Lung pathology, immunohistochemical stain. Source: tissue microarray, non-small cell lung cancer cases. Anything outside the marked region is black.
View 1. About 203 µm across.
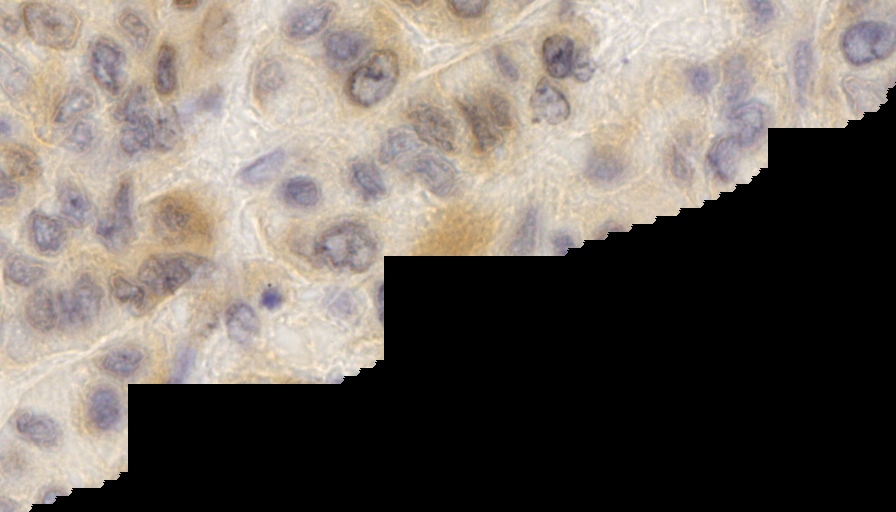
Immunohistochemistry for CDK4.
{"tissue": "tumor"}
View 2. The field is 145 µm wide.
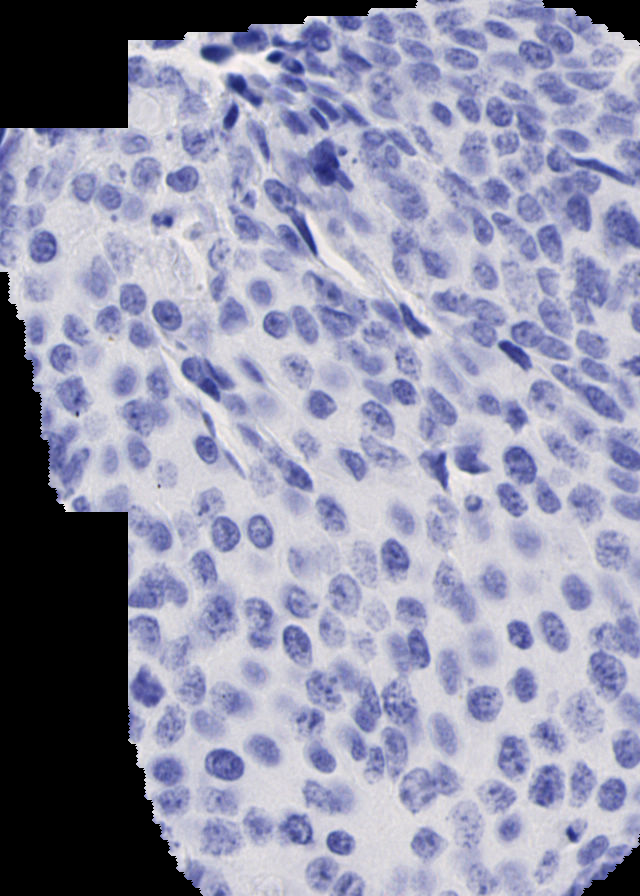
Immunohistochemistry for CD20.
{"tissue": "tumor"}
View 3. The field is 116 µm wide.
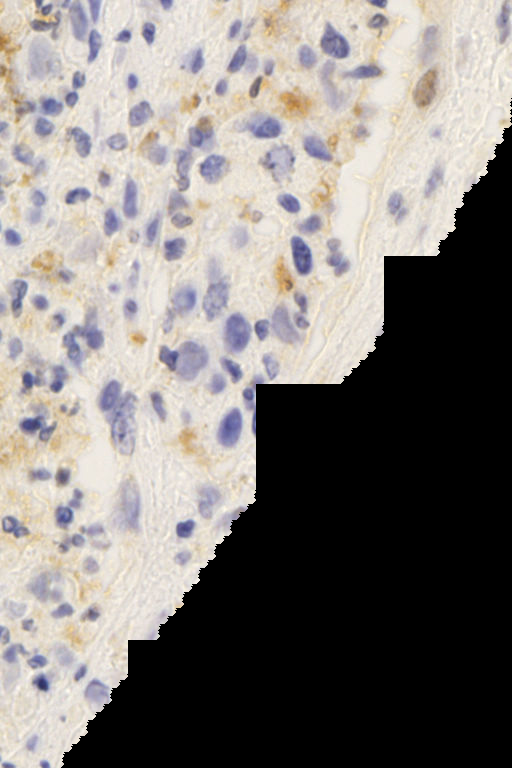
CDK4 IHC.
{"tissue": "stroma"}
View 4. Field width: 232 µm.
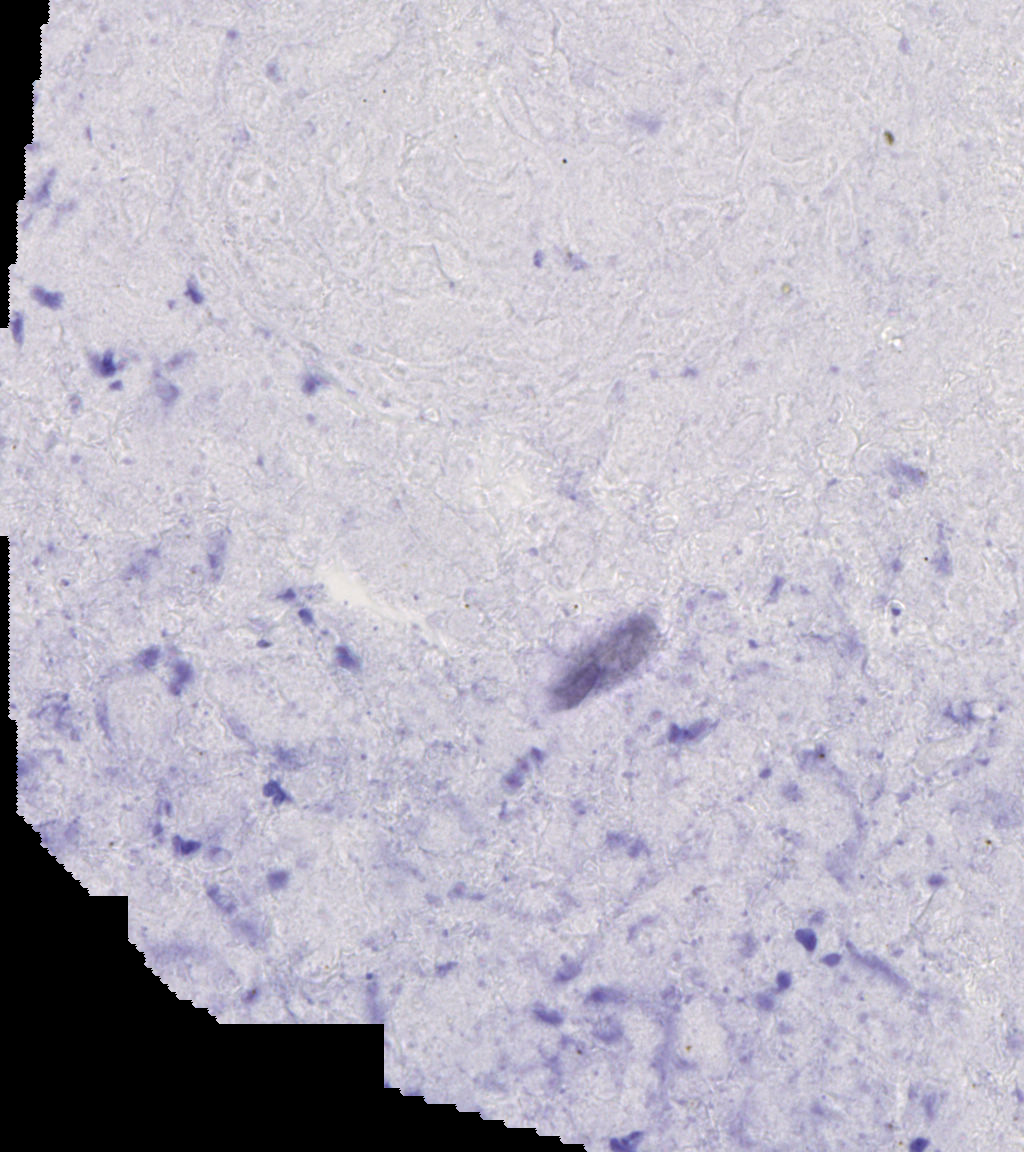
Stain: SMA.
{"tissue": "necrosis"}